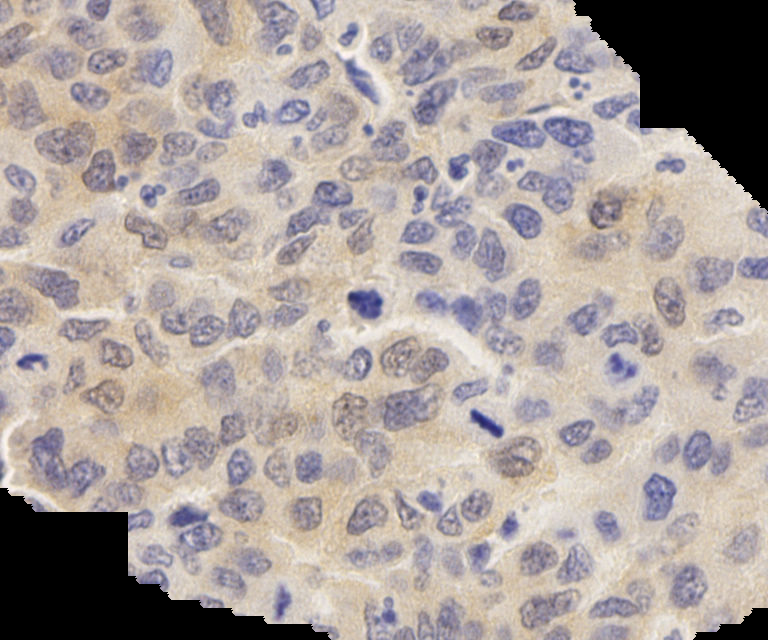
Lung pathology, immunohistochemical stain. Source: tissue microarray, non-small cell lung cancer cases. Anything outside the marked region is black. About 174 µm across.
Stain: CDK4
Tissue: tumor